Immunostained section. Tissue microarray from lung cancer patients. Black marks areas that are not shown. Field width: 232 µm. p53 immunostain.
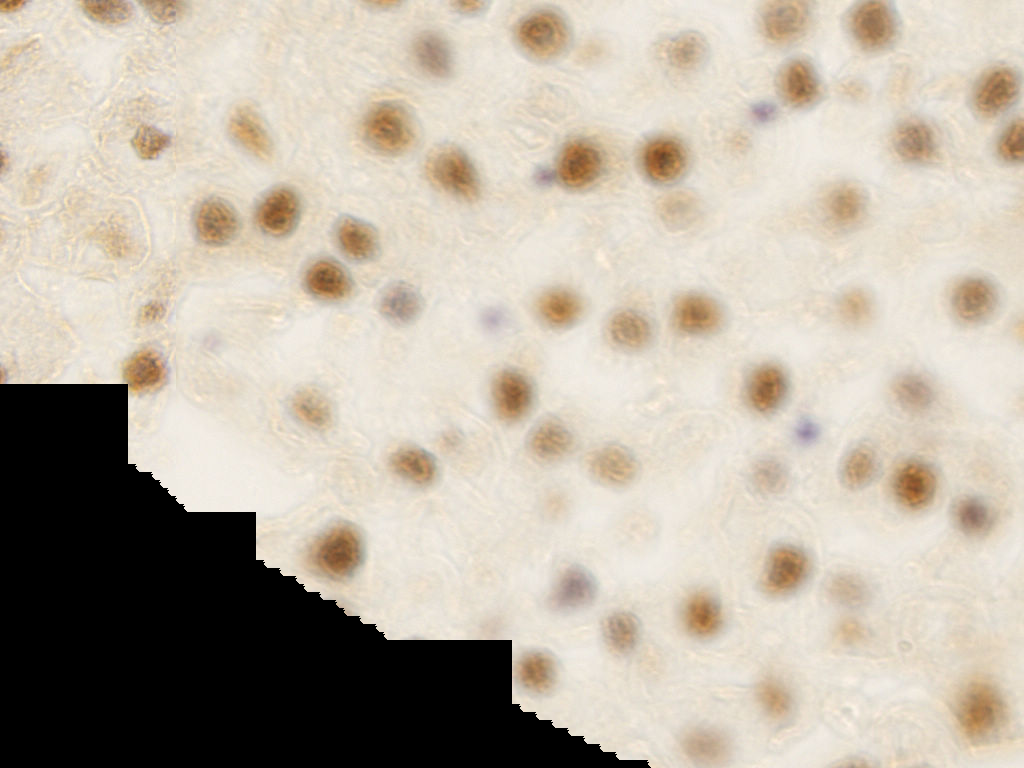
Tissue: tumor